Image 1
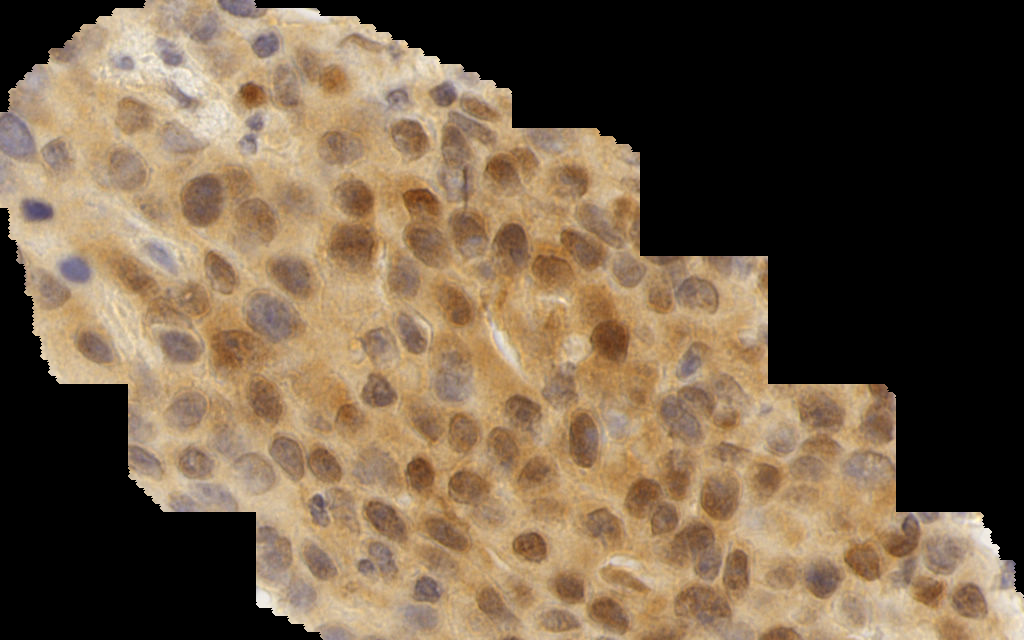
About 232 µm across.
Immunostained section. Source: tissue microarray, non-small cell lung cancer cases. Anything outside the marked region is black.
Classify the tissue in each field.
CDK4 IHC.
Tumor cells.
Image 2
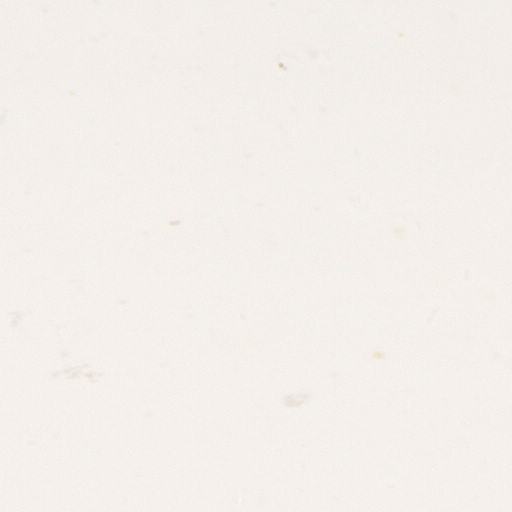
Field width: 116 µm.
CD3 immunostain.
Background.
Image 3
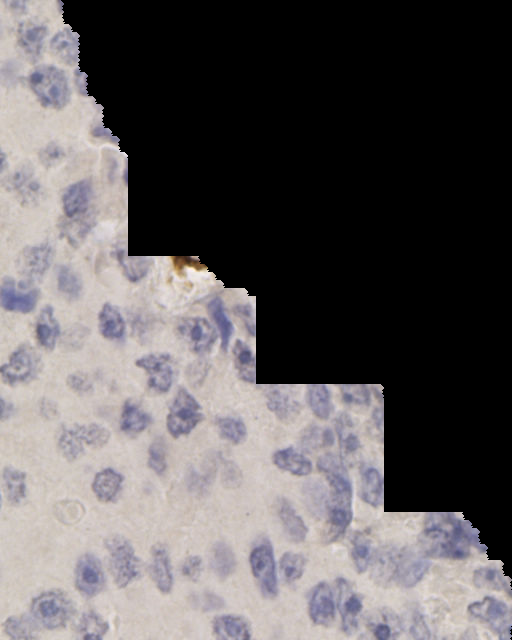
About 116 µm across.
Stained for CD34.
Tumor cells.
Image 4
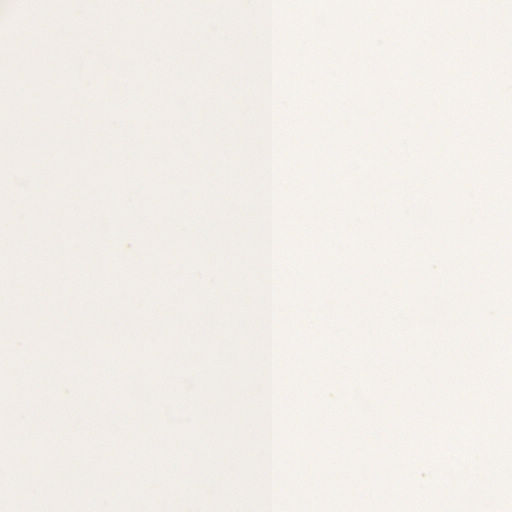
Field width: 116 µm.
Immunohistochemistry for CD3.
Background.